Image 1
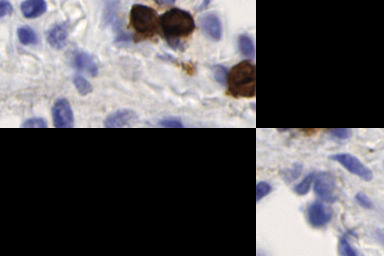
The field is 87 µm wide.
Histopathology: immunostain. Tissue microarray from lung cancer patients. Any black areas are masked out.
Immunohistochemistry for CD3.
The field consists mainly of alveoli.
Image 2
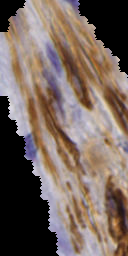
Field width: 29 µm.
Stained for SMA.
Stroma.